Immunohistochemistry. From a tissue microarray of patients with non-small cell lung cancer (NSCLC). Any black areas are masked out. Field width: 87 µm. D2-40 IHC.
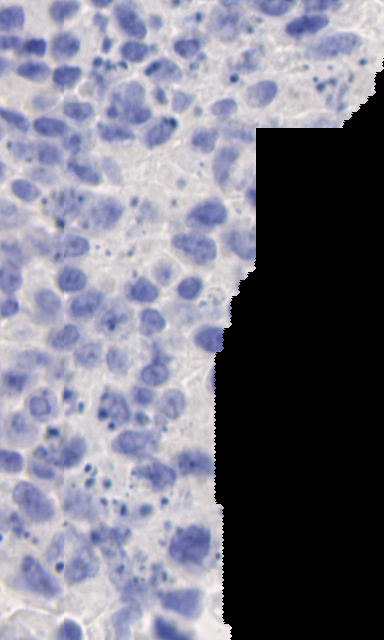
Predominantly tumor cells.